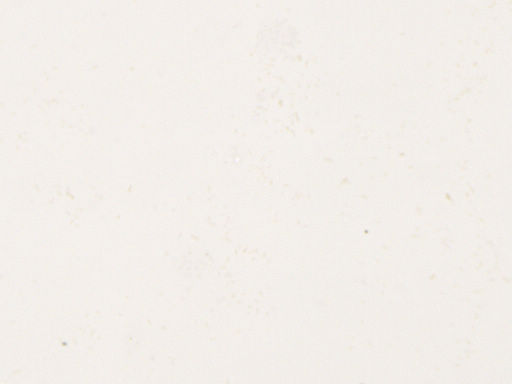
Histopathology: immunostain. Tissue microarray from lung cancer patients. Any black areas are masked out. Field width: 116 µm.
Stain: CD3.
{"tissue": "background"}